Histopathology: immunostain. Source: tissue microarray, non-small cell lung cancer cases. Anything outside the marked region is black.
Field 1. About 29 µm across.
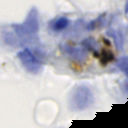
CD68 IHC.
The field consists mainly of alveoli.
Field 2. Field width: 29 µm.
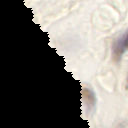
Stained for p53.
Predominantly alveoli.
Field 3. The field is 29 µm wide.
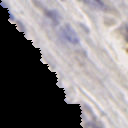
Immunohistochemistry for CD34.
Predominantly stroma.